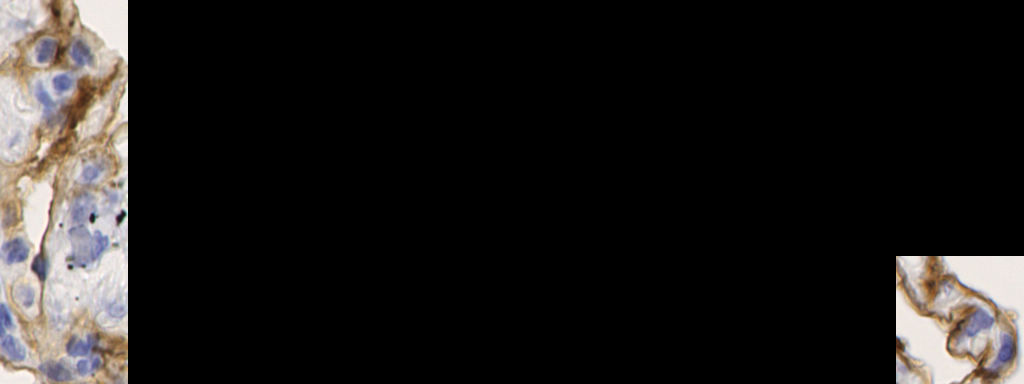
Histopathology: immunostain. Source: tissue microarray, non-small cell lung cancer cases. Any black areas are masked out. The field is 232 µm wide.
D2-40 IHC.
Tissue type: alveoli.